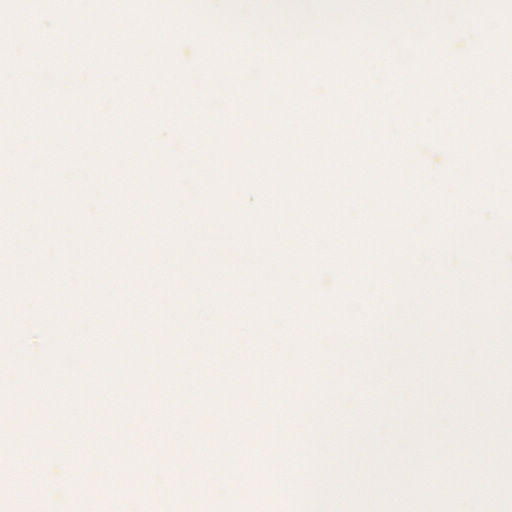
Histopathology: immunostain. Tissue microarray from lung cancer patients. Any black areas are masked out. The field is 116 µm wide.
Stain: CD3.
Tissue type: background.